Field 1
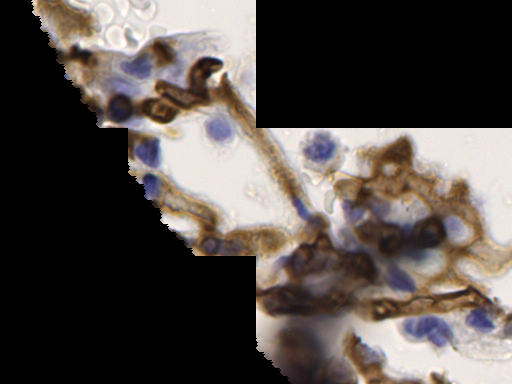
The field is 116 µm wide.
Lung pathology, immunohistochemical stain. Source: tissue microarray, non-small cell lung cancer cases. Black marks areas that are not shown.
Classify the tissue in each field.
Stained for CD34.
Alveoli.
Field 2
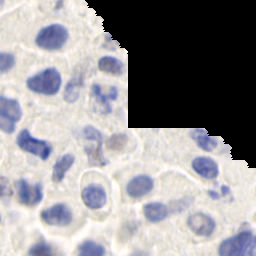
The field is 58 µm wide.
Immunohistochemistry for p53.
Stromal tissue.